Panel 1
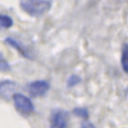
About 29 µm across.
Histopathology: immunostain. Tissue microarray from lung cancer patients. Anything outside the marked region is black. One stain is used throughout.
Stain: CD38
Tissue: alveoli
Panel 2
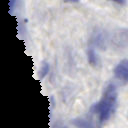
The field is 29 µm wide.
Tissue: alveoli